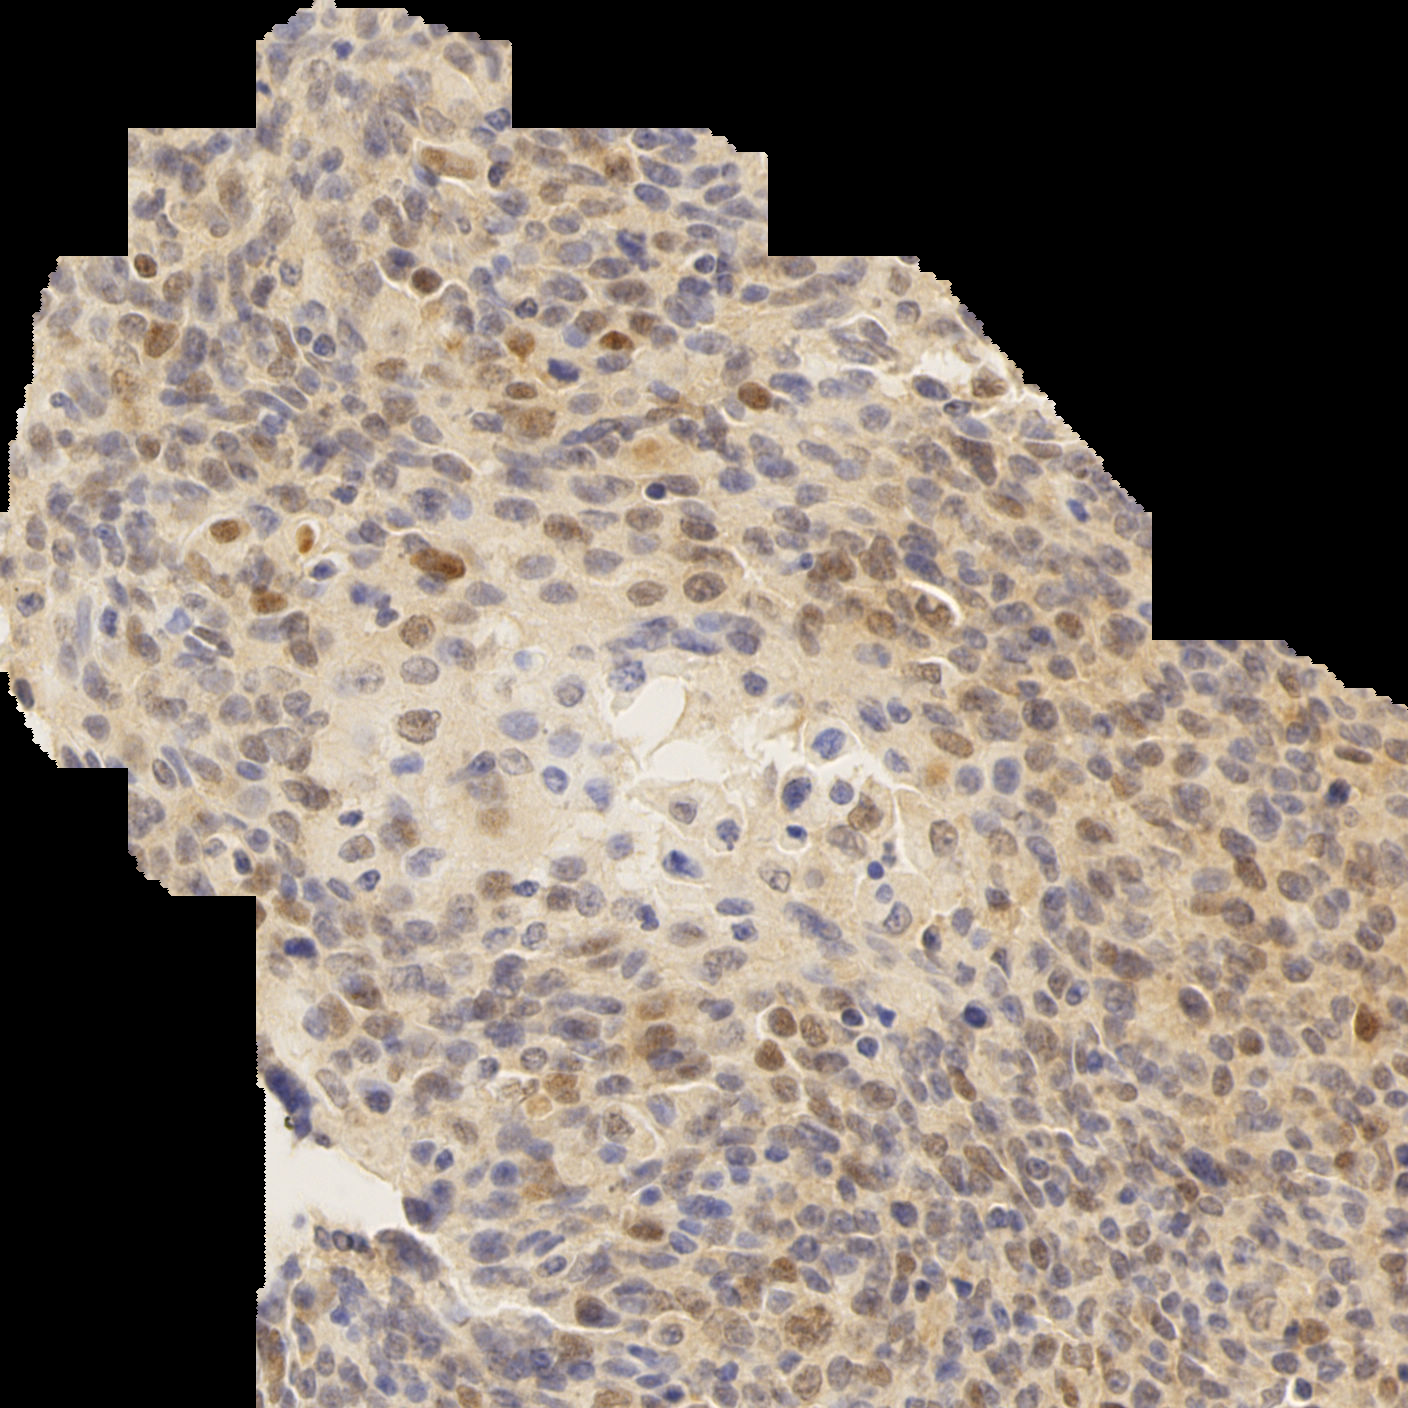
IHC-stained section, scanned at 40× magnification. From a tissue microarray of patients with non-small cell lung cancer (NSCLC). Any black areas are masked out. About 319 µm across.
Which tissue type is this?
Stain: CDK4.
Tumor tissue.